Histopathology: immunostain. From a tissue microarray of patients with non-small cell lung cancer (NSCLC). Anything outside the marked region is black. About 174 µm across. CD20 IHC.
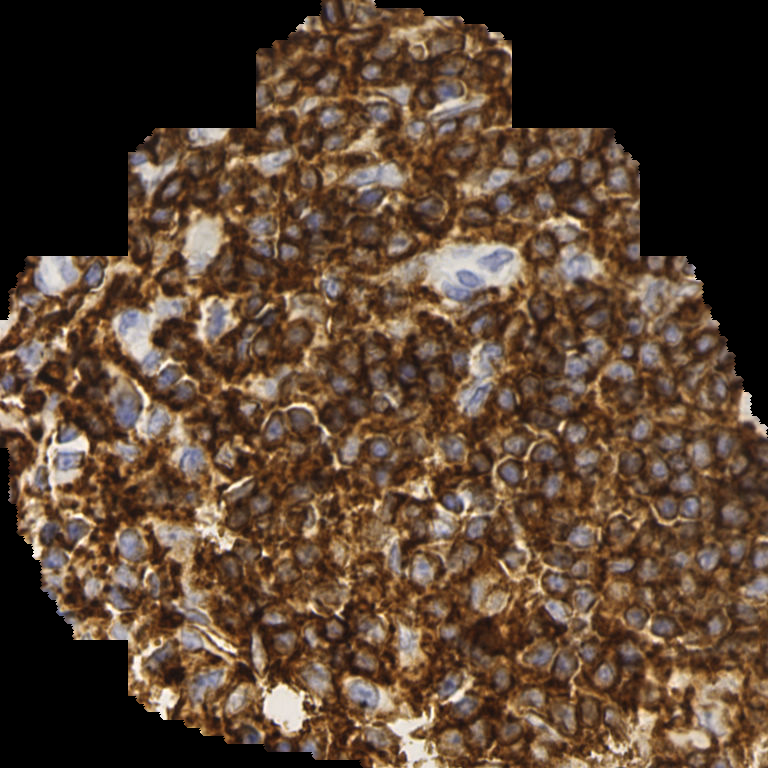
The field consists mainly of immune cells.